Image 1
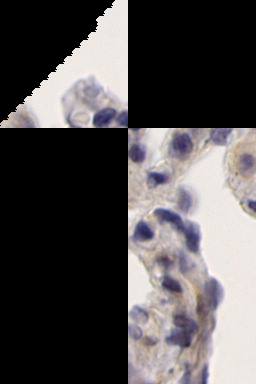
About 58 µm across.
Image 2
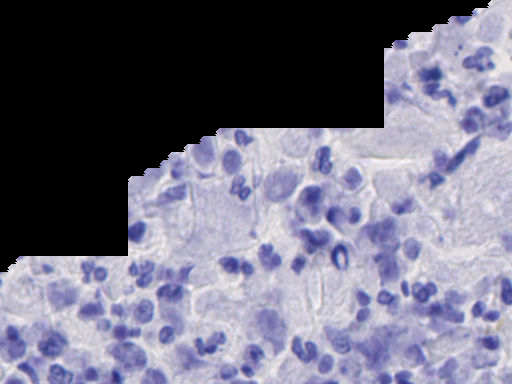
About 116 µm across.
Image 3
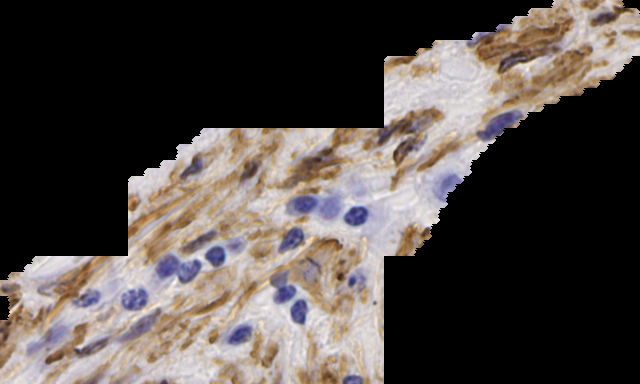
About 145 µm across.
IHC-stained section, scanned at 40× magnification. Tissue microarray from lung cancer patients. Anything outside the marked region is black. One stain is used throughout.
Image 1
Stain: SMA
Tissue: alveoli
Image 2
Tissue: necrosis
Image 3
Tissue: stroma